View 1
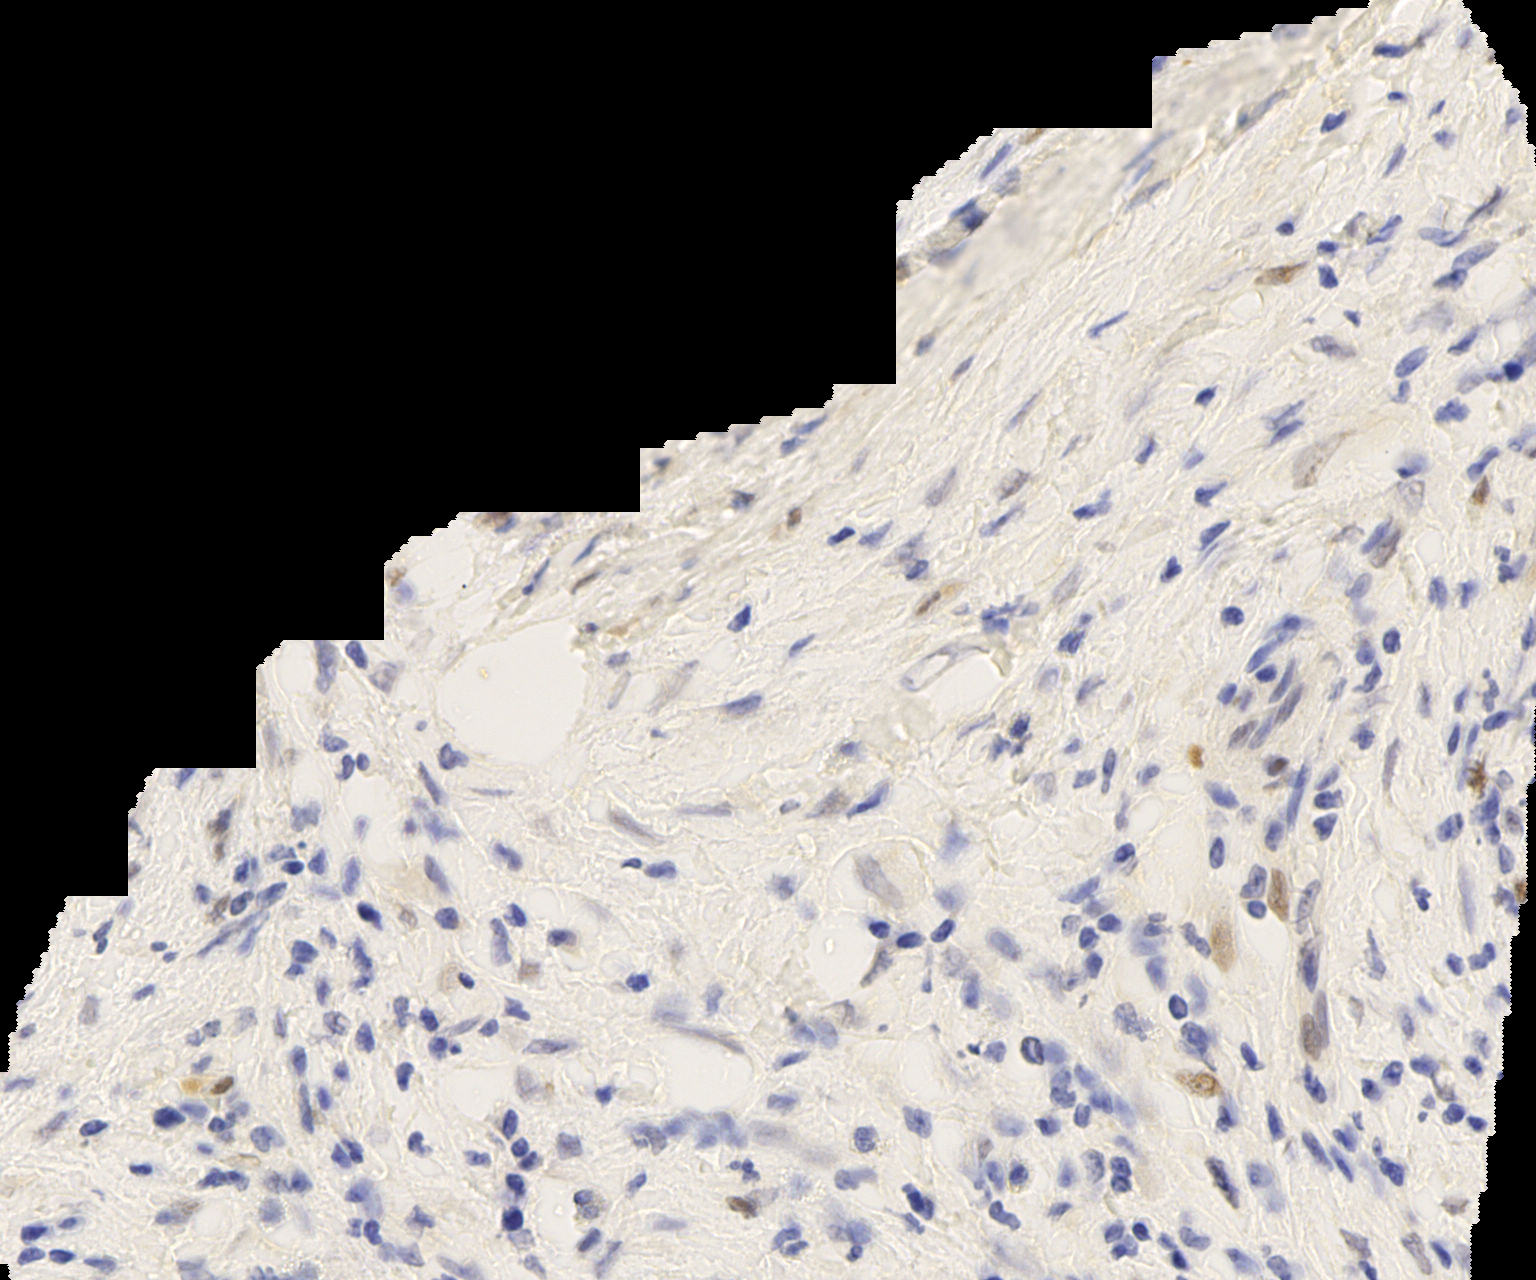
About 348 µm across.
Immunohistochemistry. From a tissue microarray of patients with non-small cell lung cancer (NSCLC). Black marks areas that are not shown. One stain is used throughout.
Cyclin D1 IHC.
Stromal tissue.
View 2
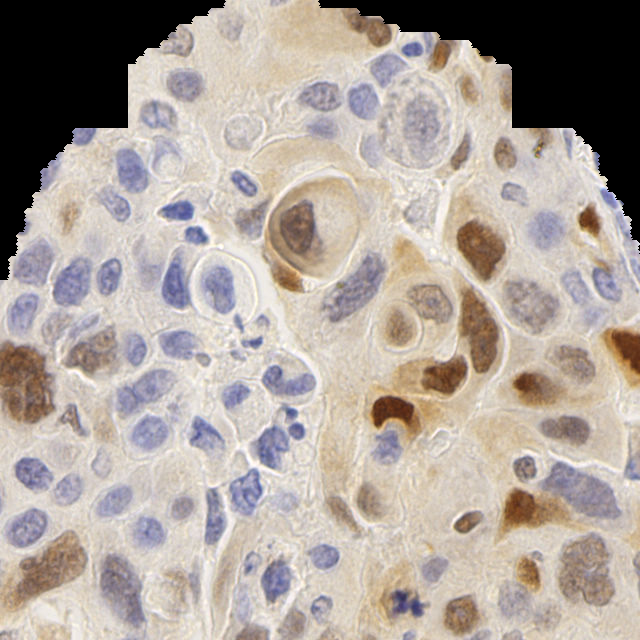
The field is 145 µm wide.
This field shows tumor cells.
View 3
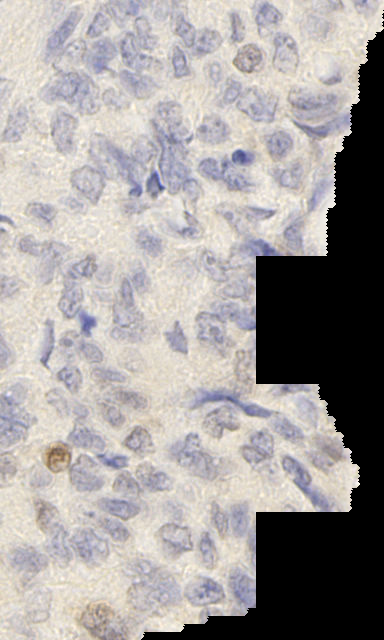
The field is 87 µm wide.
Tissue type: tumor cells.